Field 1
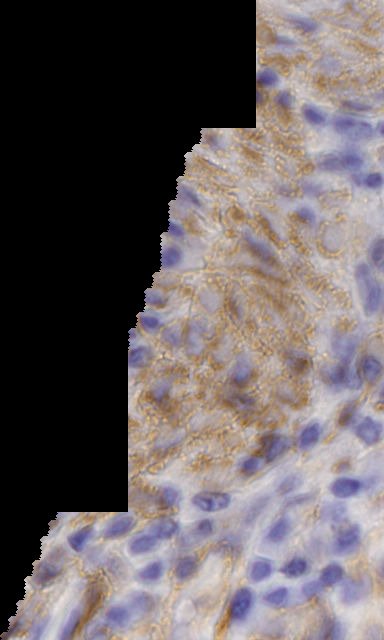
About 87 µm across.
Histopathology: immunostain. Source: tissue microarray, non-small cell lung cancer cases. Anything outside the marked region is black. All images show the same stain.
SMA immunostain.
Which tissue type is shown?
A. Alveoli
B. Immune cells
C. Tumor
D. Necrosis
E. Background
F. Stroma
F. Stroma
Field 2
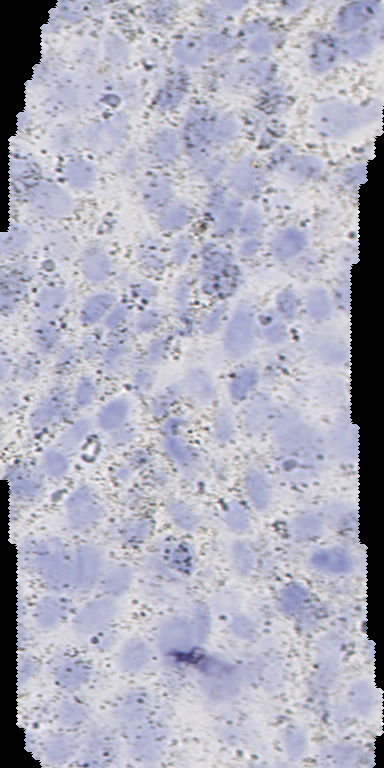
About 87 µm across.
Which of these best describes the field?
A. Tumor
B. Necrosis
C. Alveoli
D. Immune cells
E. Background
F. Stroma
A. Tumor